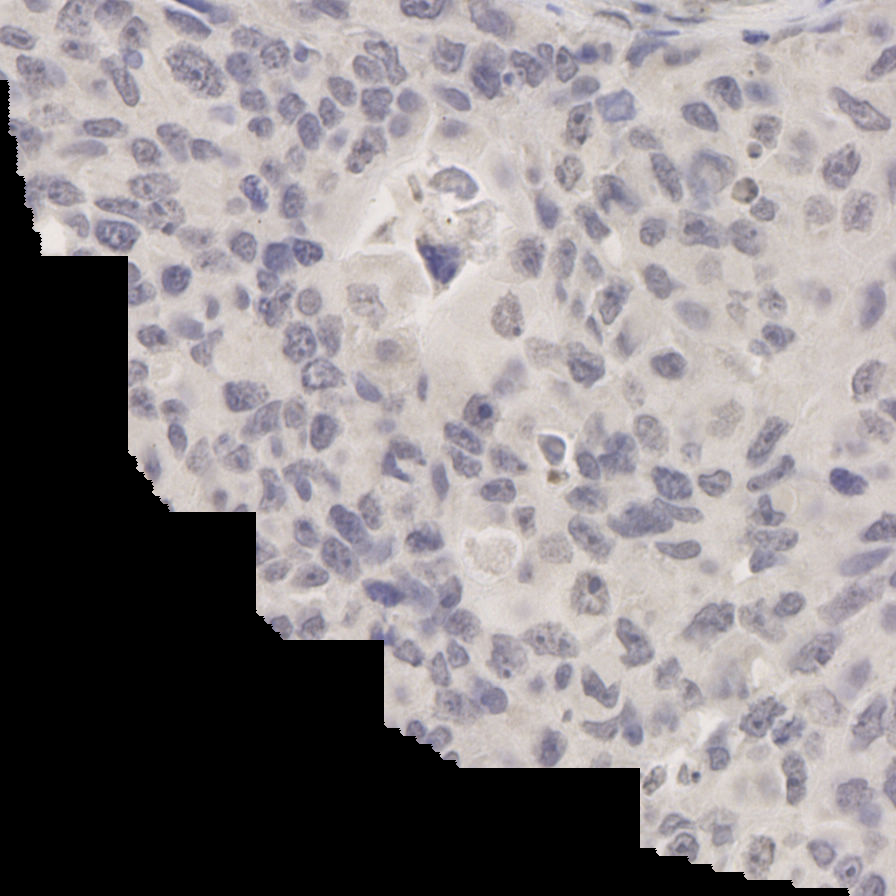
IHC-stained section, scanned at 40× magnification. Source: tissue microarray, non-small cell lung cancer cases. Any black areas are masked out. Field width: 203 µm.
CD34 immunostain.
{"tissue": "tumor"}